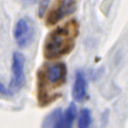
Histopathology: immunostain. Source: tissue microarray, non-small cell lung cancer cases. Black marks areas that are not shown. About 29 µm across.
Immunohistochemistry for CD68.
Predominantly alveolar tissue.